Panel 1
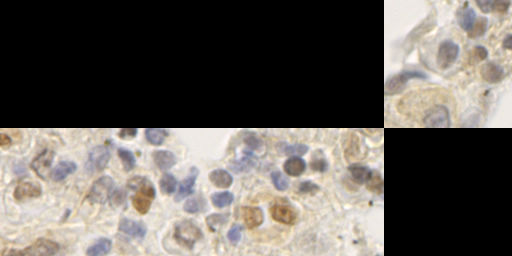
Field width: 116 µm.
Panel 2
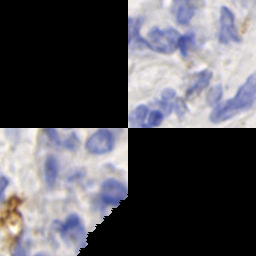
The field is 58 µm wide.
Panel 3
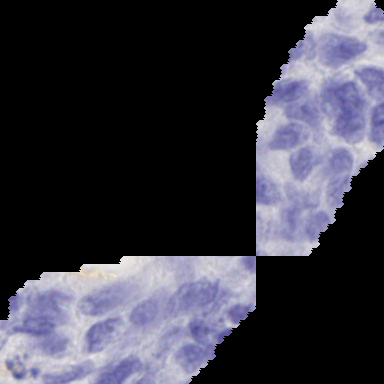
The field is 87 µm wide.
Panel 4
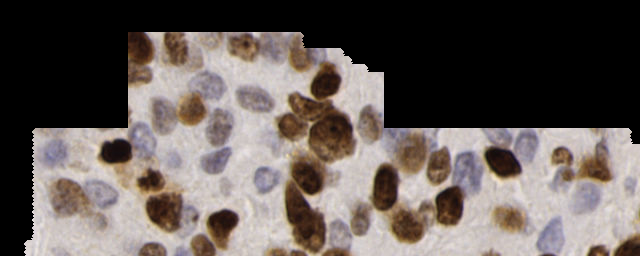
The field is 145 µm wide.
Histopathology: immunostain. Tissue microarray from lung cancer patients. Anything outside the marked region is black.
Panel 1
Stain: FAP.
{"tissue": "alveoli"}
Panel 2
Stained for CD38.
{"tissue": "alveoli"}
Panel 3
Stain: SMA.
{"tissue": "tumor"}
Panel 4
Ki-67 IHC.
{"tissue": "tumor"}